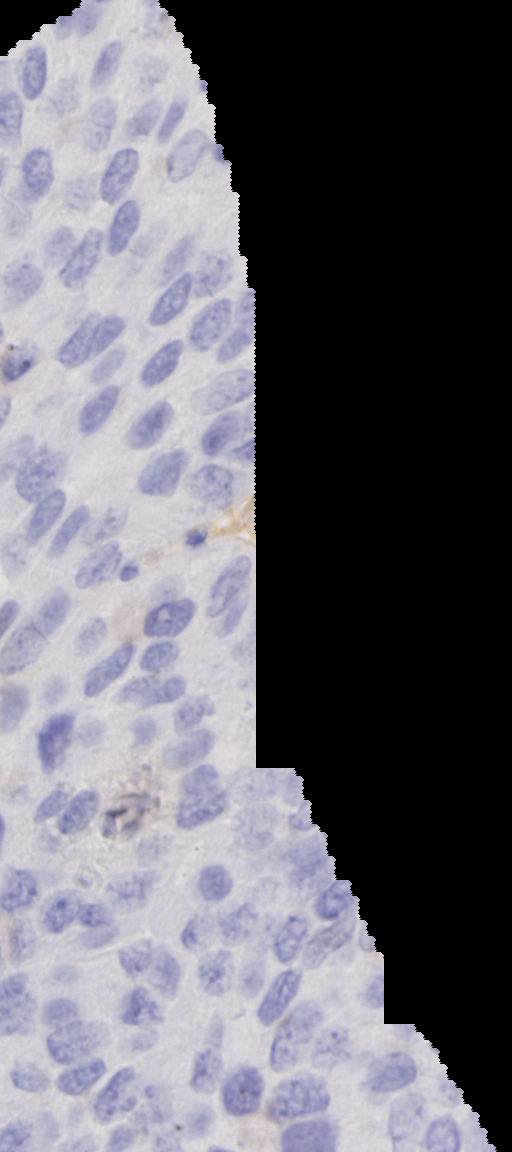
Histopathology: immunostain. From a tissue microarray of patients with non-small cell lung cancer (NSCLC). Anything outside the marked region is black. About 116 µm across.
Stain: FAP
Tissue: tumor